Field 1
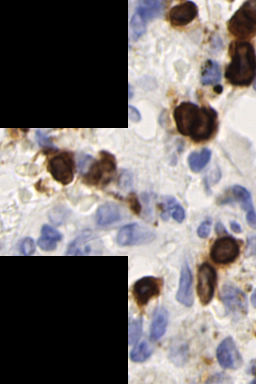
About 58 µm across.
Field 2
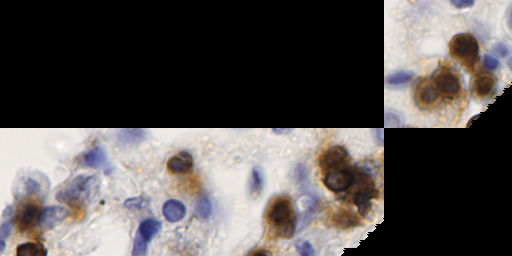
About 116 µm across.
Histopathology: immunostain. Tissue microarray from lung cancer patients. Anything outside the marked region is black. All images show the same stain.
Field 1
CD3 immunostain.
The region was marked as alveoli.
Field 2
The field consists mainly of alveoli.